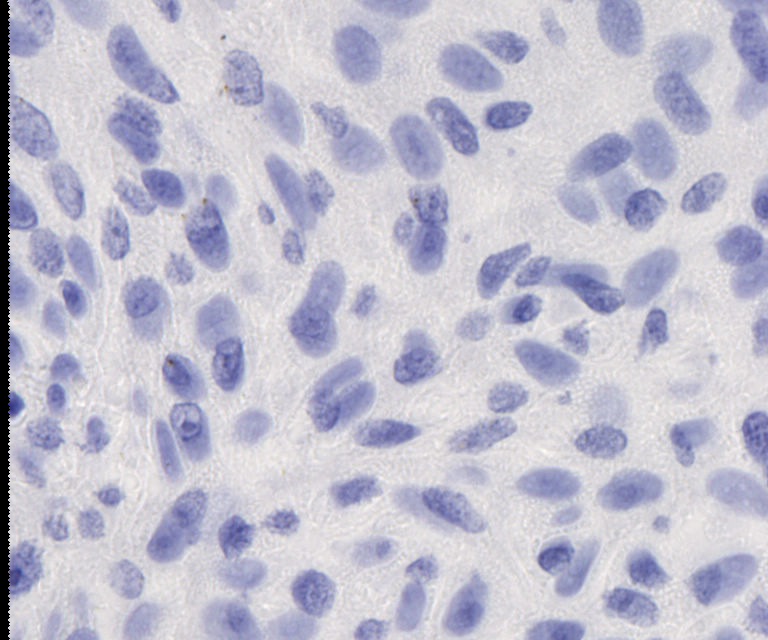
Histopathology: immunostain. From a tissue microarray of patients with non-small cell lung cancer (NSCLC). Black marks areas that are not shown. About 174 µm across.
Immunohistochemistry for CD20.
{"tissue": "tumor"}